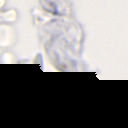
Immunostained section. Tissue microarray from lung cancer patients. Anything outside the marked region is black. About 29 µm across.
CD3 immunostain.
Tissue type: alveoli.